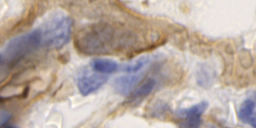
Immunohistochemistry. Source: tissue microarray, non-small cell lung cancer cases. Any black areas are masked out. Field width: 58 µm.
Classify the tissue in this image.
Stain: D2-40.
Alveolar tissue.